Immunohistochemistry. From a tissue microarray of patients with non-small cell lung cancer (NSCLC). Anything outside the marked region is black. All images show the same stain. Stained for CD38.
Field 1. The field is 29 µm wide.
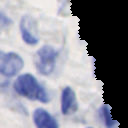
Predominantly alveolar tissue.
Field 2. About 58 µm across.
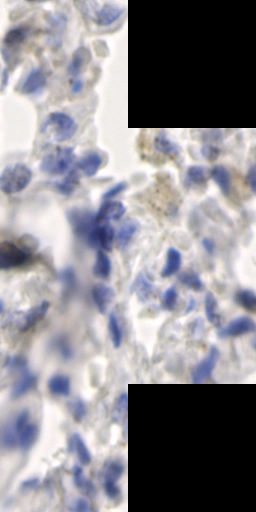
Tissue type: alveolar tissue.